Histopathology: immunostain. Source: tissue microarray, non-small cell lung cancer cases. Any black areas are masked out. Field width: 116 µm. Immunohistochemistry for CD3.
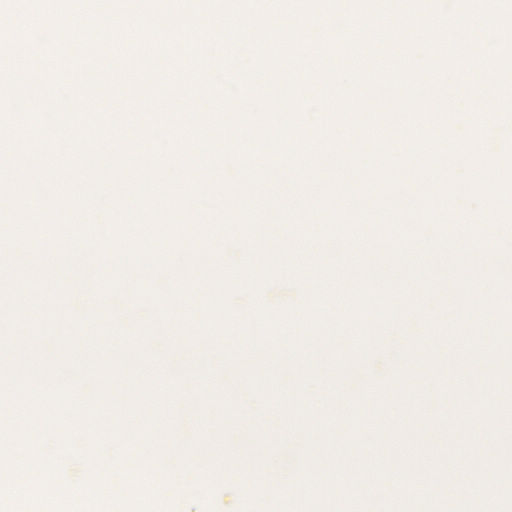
Labeled "background".